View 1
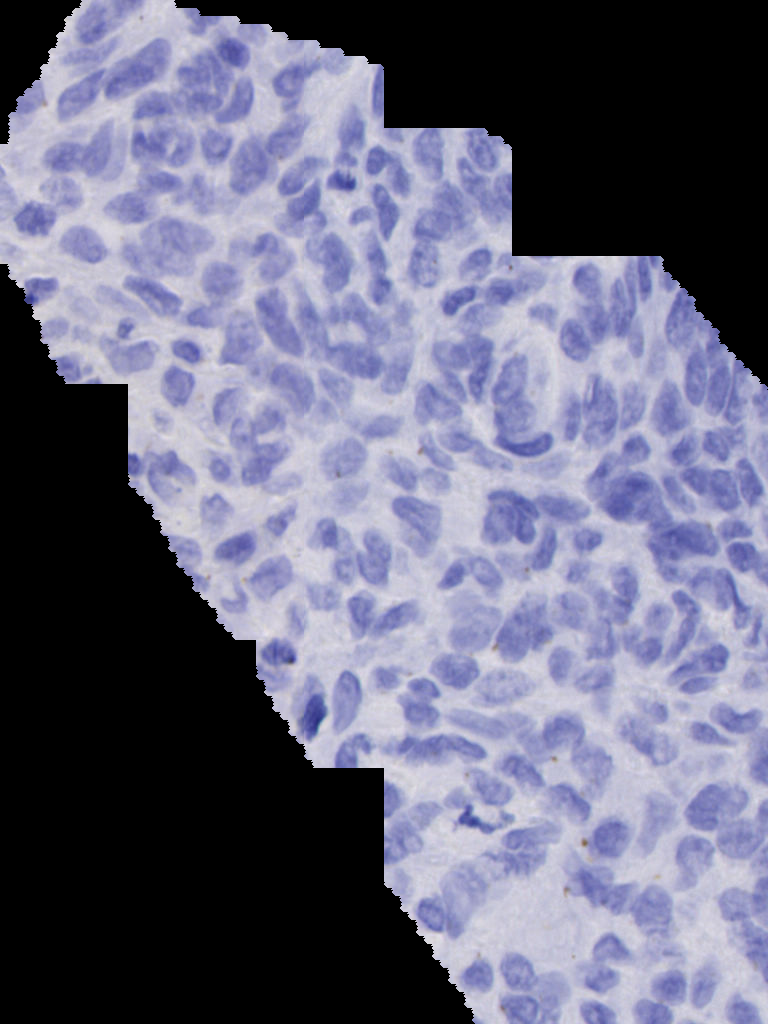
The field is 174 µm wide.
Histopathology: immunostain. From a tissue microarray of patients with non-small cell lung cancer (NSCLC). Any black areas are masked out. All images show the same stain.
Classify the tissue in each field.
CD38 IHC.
Tumor tissue.
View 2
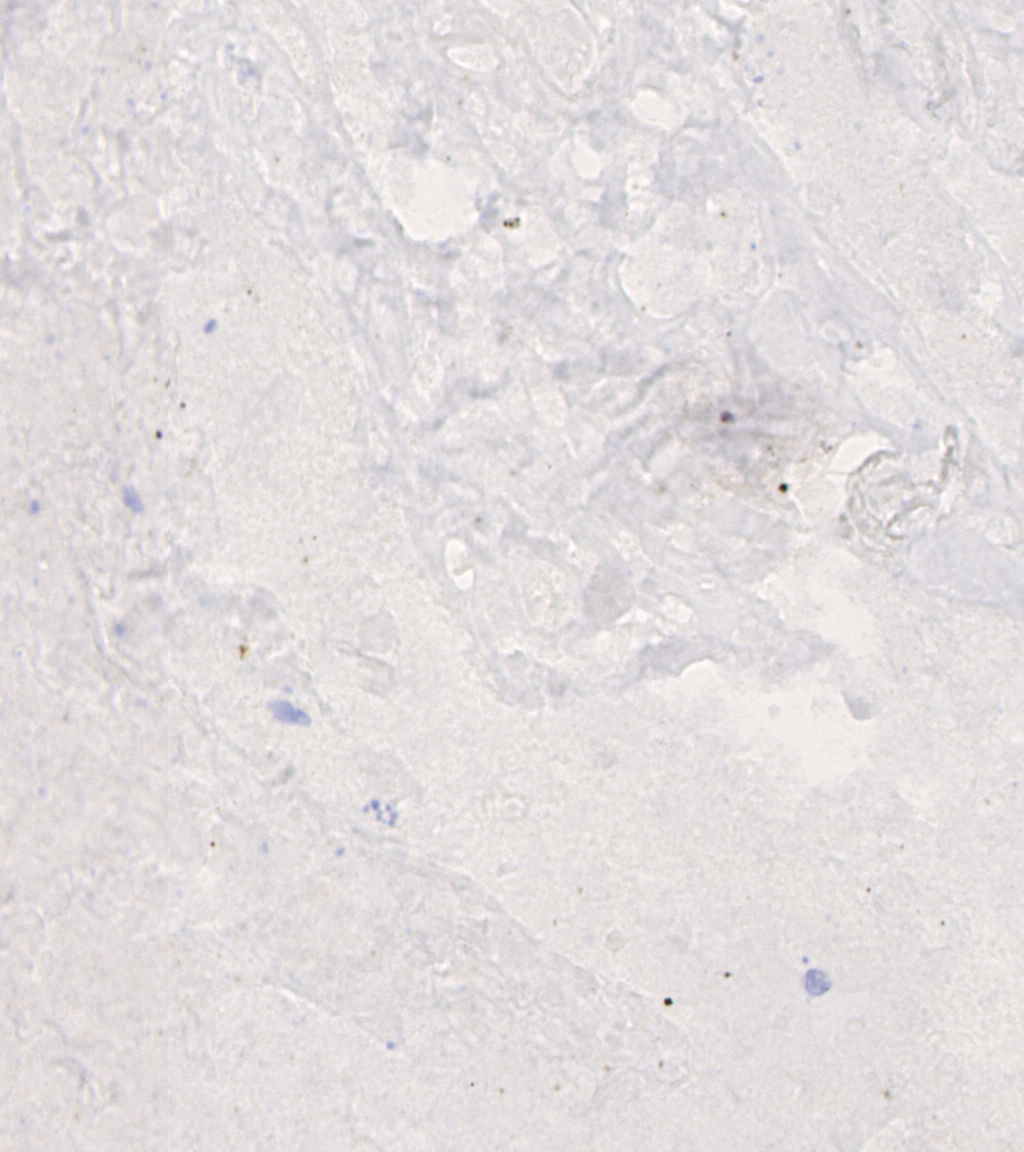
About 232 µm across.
Necrosis.
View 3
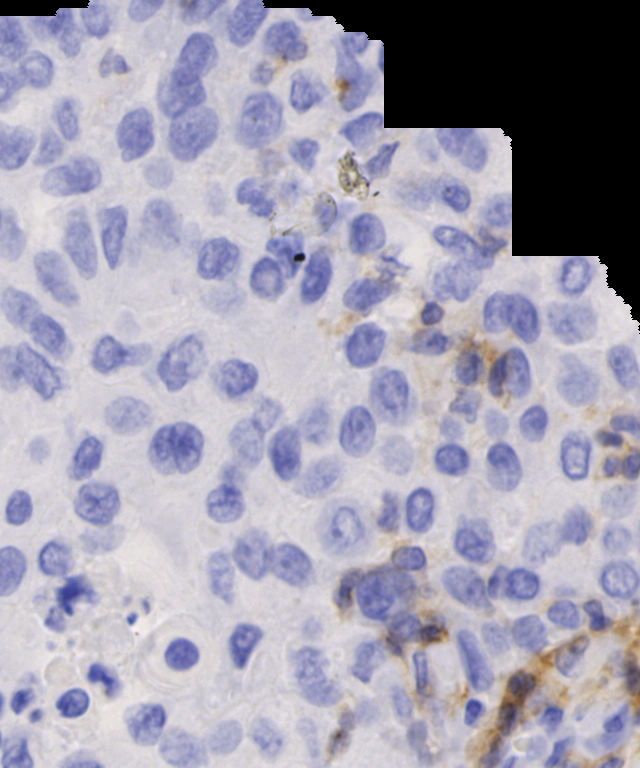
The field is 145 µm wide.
Tumor tissue.